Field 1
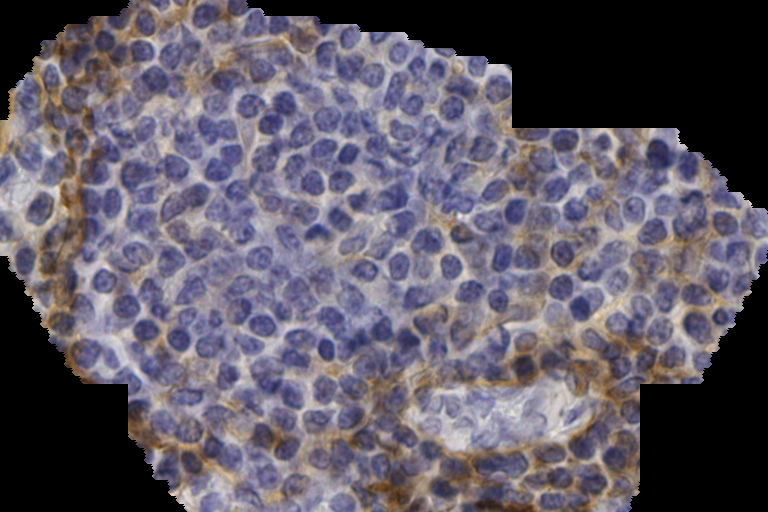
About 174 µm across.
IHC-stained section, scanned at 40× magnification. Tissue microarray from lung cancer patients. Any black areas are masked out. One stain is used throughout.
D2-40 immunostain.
The field consists mainly of immune cells.
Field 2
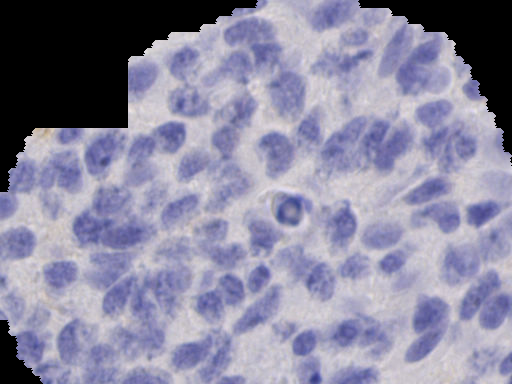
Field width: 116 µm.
Tissue type: tumor cells.